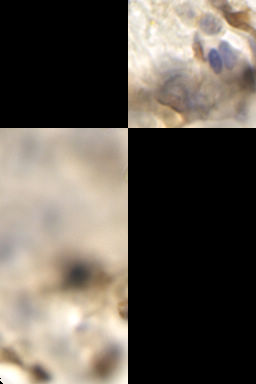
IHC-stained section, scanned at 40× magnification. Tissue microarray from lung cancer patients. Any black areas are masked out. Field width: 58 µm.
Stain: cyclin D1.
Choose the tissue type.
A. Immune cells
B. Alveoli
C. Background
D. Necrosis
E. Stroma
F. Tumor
B. Alveoli